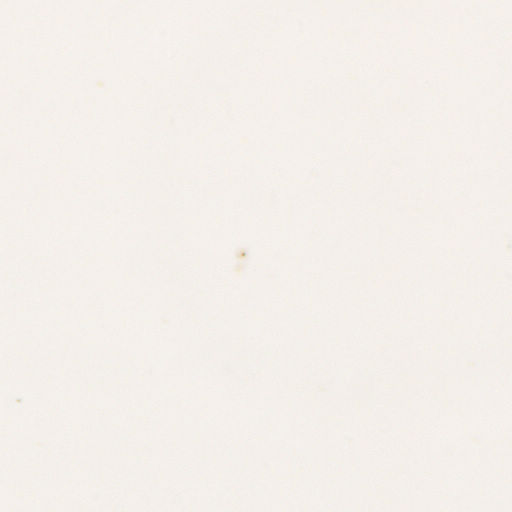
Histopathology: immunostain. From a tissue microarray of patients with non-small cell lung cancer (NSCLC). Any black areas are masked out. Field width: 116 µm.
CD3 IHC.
Background.